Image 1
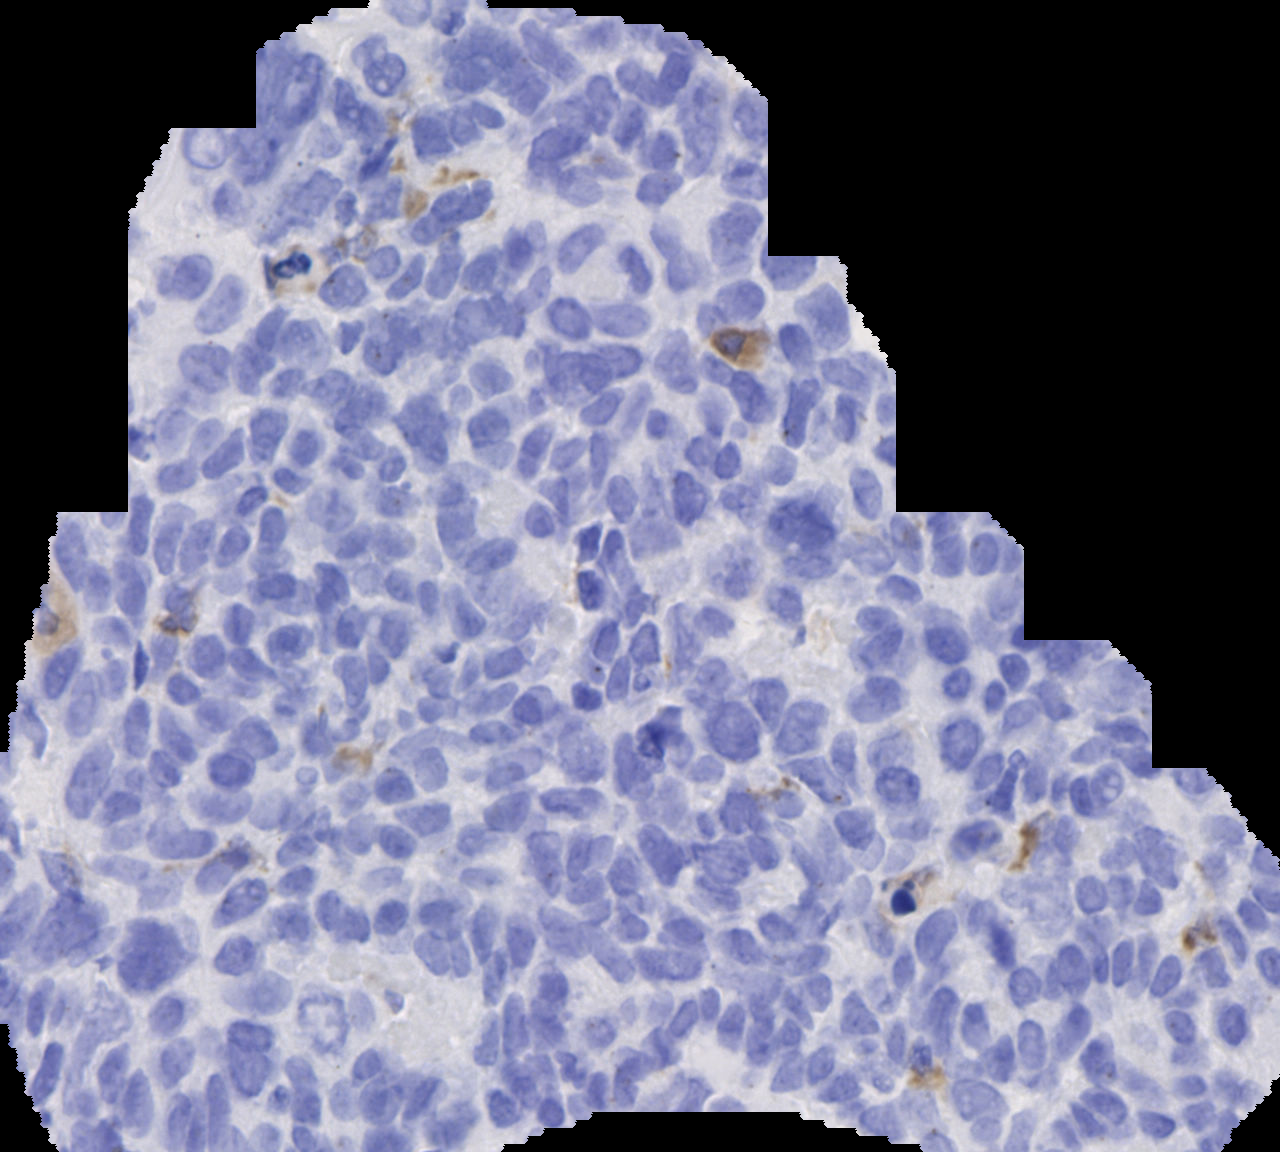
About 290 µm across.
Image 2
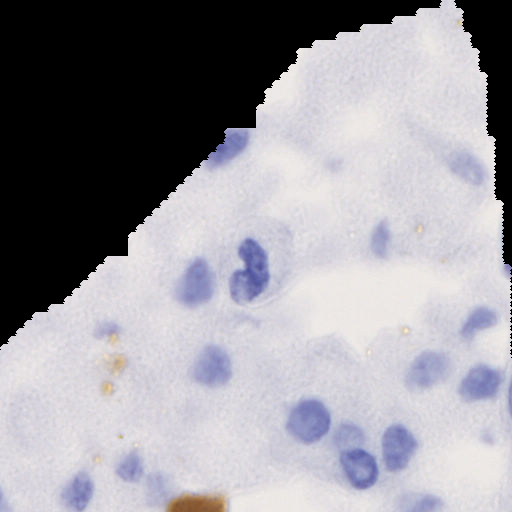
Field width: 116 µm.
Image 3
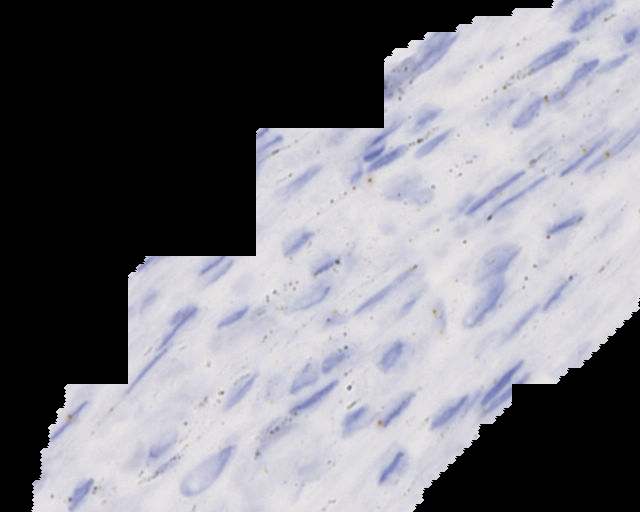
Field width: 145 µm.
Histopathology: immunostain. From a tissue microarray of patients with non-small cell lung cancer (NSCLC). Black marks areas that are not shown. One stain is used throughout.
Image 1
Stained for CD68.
The field consists mainly of tumor tissue.
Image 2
Tissue type: tumor tissue.
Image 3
Tissue type: stromal tissue.